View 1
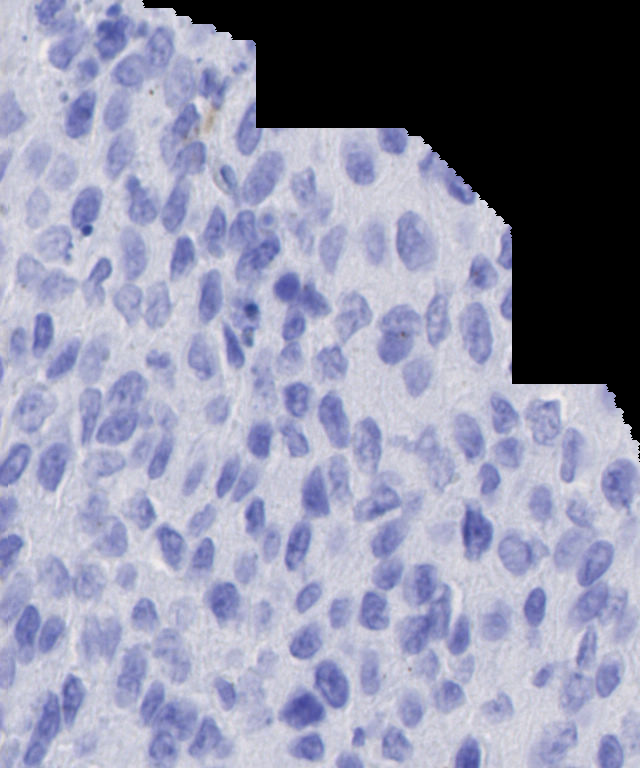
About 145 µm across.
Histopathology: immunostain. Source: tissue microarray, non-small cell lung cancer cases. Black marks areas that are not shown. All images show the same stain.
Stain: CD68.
{"tissue": "tumor"}
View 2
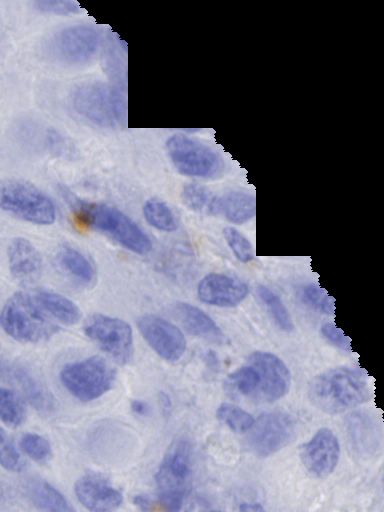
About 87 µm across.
{"tissue": "tumor"}
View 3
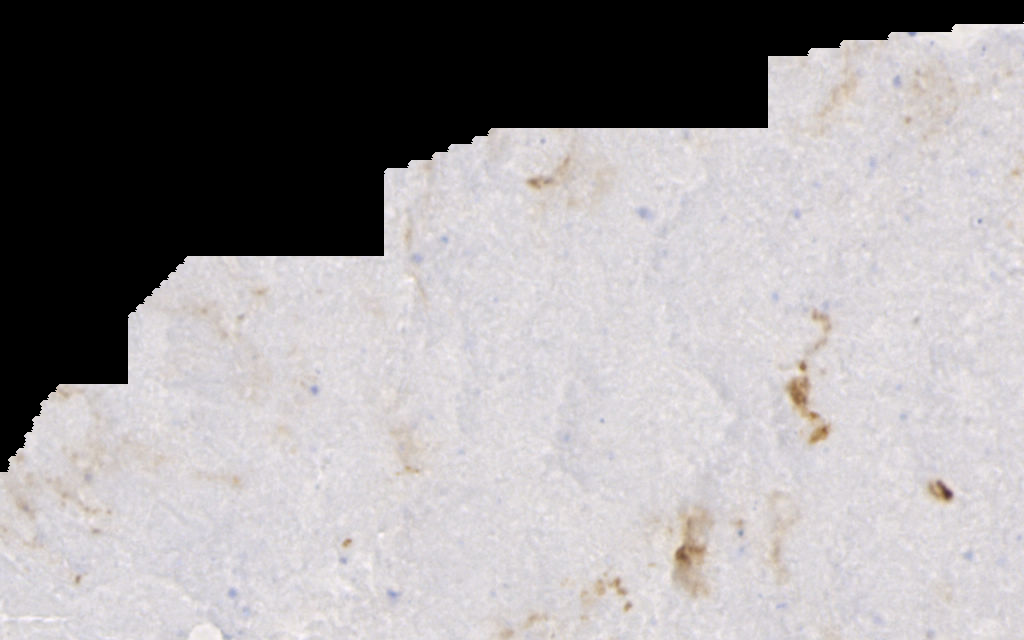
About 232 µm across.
{"tissue": "necrosis"}
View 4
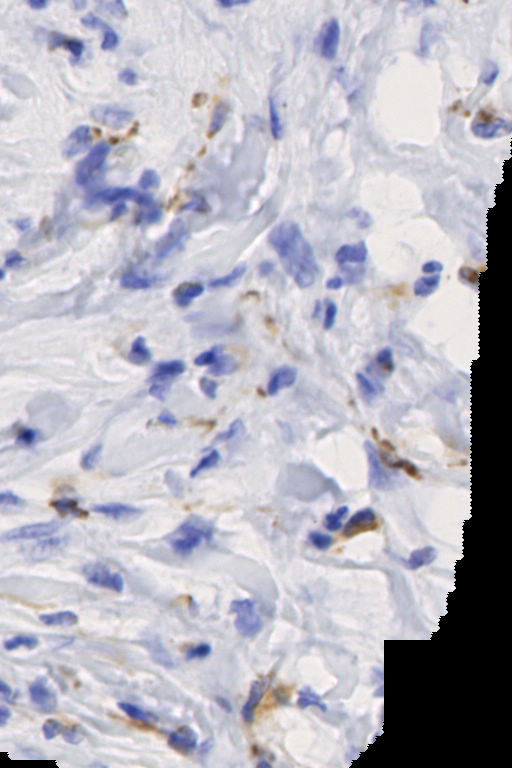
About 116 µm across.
{"tissue": "stroma"}
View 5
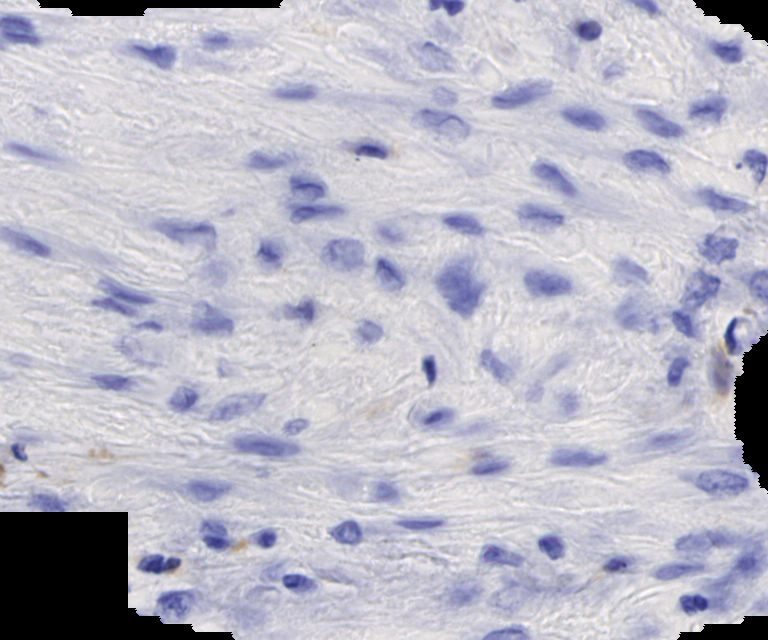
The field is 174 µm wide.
{"tissue": "stroma"}
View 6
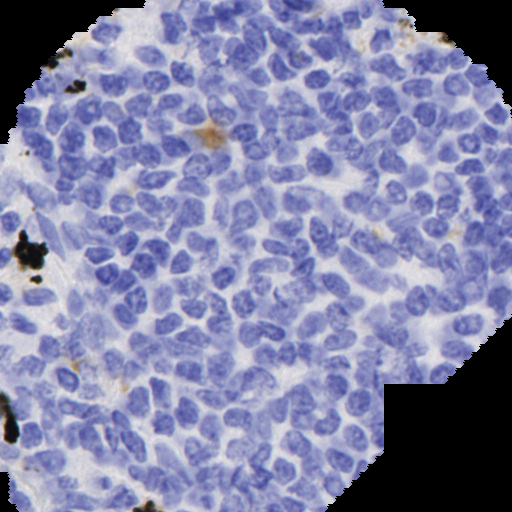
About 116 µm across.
{"tissue": "immune cells"}